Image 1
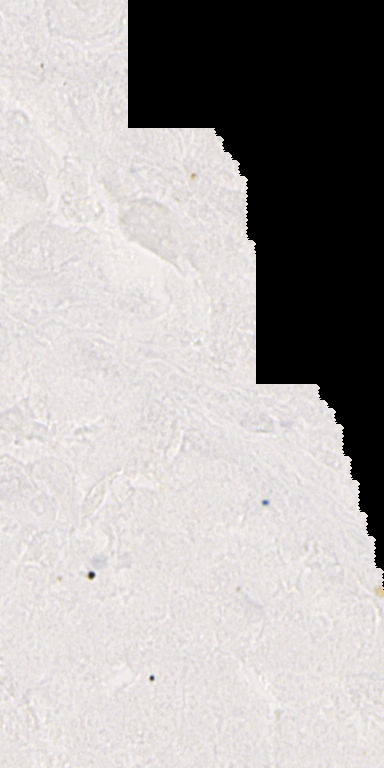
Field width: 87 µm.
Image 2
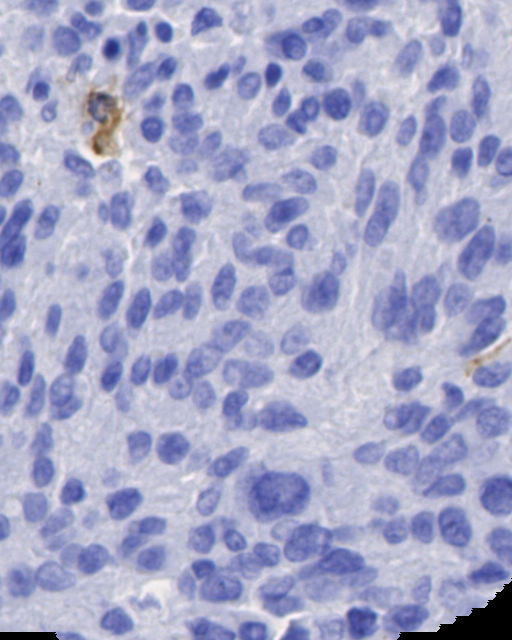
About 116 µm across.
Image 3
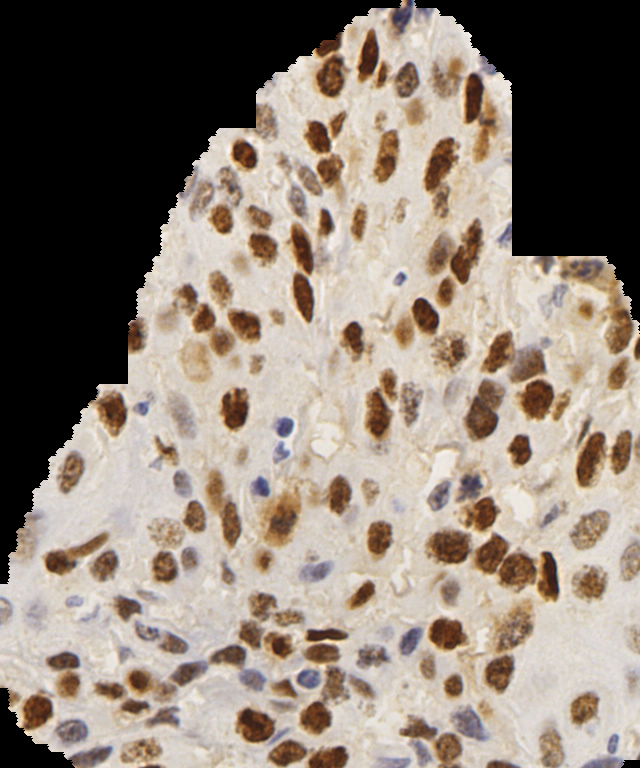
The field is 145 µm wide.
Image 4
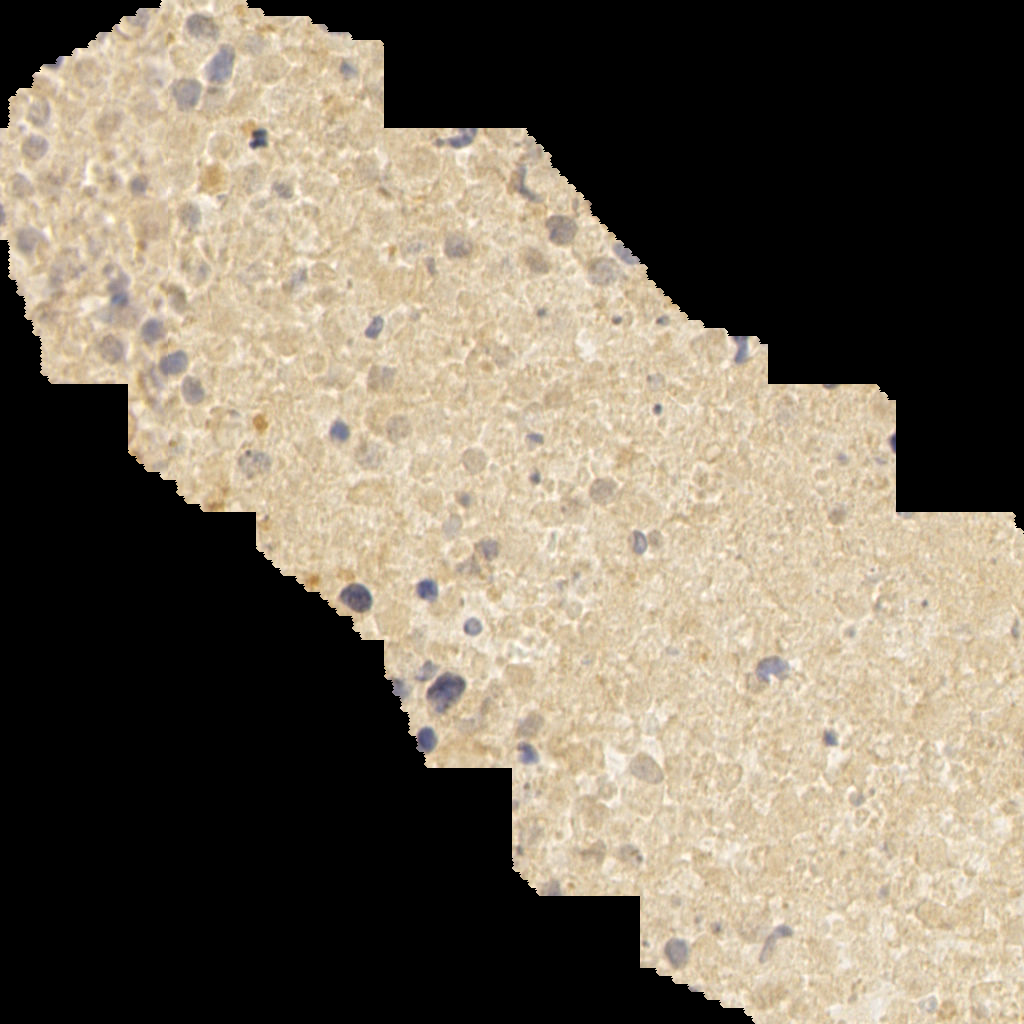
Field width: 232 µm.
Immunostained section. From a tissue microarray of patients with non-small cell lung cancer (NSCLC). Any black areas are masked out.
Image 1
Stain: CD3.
Tissue type: necrotic tissue.
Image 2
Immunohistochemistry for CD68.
This field shows tumor.
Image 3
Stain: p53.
This field shows tumor.
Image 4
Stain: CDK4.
This field shows necrotic tissue.